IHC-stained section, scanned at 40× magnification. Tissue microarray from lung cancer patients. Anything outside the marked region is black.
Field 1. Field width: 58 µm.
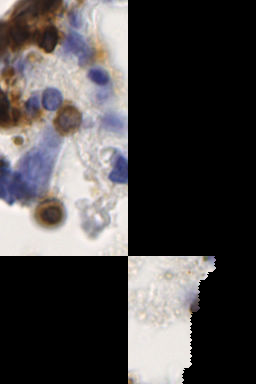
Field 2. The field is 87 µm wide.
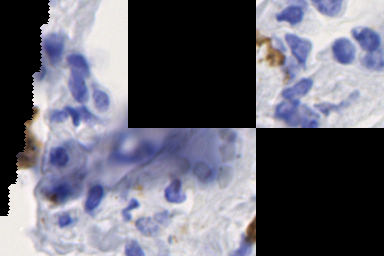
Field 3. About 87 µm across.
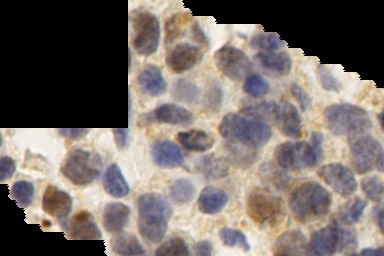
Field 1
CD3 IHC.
{"tissue": "alveoli"}
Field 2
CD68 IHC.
{"tissue": "alveoli"}
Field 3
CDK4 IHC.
{"tissue": "tumor"}